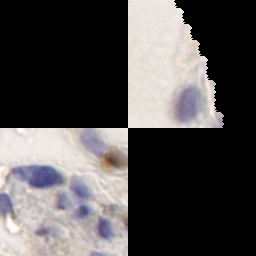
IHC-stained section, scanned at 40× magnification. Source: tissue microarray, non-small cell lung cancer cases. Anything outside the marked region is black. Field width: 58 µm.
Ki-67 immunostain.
{"tissue": "alveoli"}